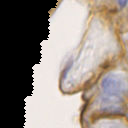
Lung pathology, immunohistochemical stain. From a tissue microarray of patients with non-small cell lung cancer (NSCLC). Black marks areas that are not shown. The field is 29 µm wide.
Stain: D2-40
Tissue: alveoli